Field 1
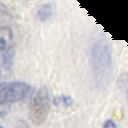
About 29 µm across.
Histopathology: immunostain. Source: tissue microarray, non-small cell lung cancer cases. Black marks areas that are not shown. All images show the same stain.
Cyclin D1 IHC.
{"tissue": "stroma"}
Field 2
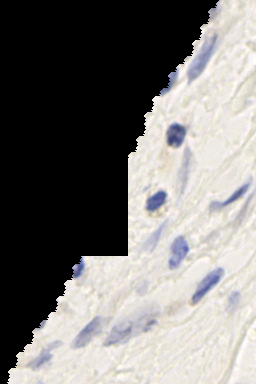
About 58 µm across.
{"tissue": "stroma"}
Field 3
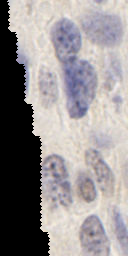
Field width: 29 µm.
{"tissue": "tumor"}